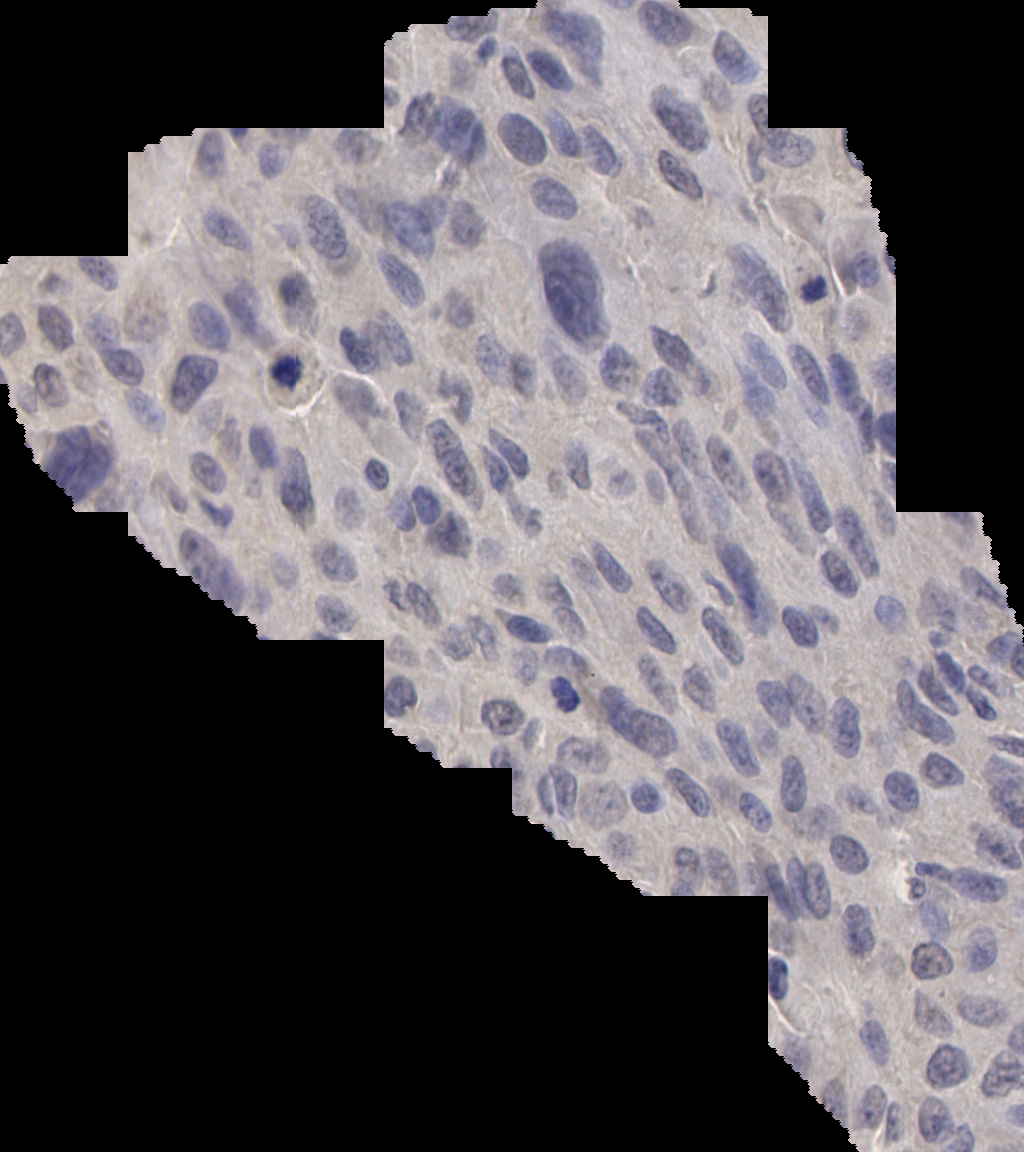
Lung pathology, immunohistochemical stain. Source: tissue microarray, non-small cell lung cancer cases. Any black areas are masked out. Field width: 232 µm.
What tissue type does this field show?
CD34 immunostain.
Tumor cells.